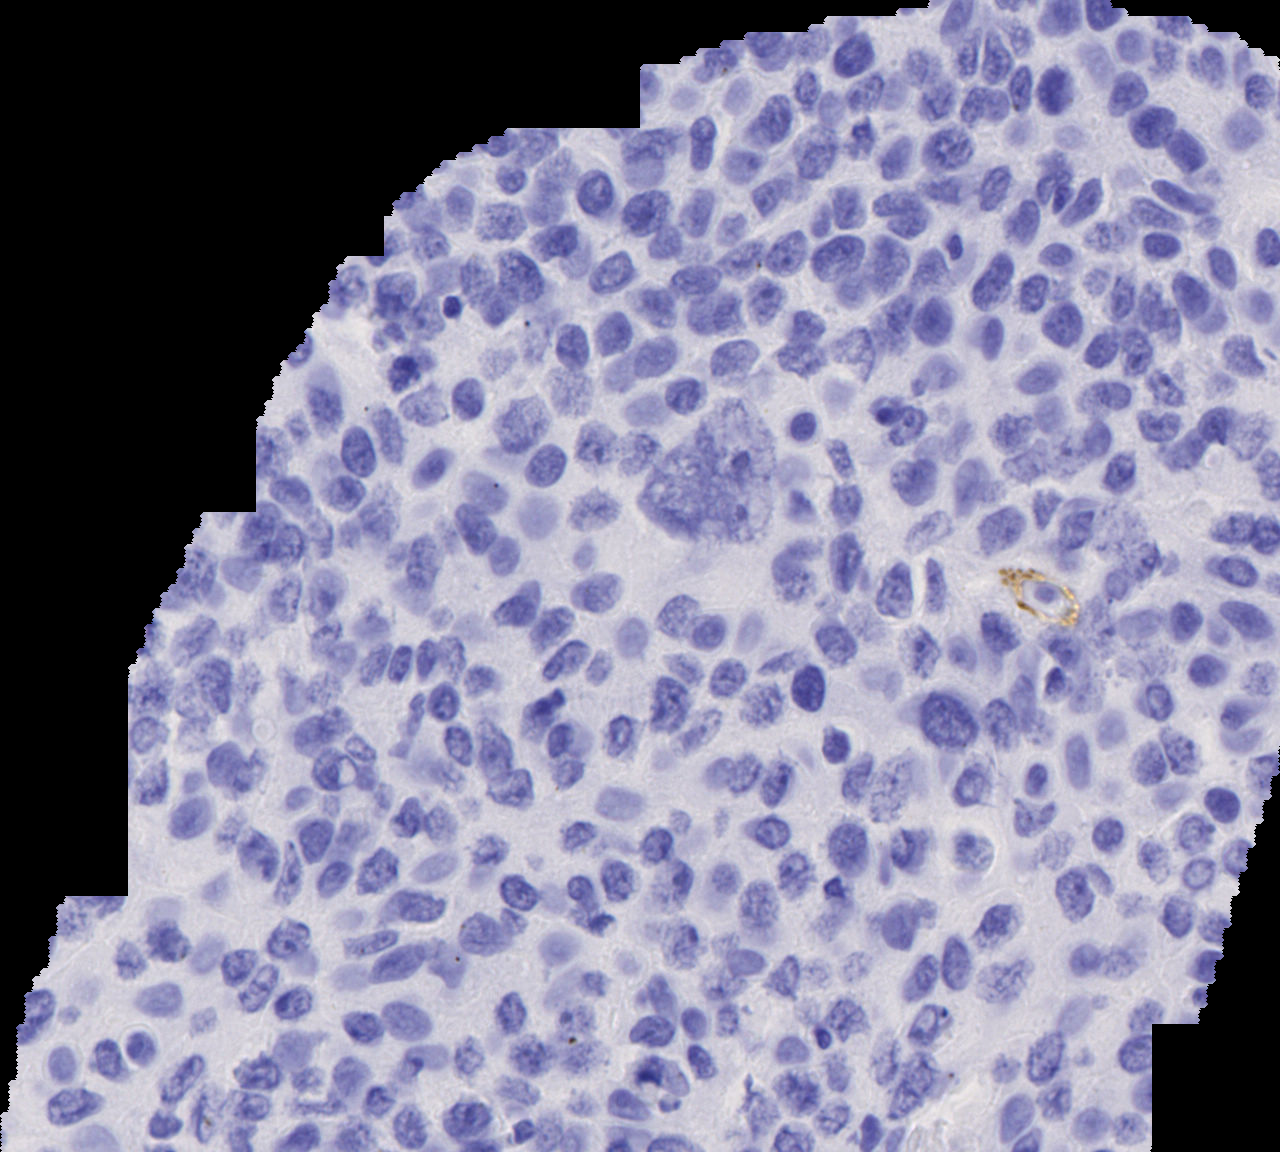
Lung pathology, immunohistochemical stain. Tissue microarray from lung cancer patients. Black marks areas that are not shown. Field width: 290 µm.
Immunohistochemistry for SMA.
Tissue type: tumor tissue.